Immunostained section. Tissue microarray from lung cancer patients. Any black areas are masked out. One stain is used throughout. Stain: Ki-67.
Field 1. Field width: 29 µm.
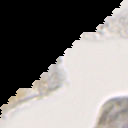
Tissue: alveoli
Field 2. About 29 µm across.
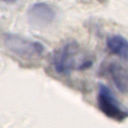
Tissue: alveoli
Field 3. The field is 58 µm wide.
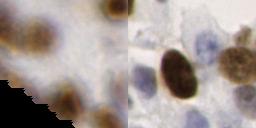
Tissue: tumor